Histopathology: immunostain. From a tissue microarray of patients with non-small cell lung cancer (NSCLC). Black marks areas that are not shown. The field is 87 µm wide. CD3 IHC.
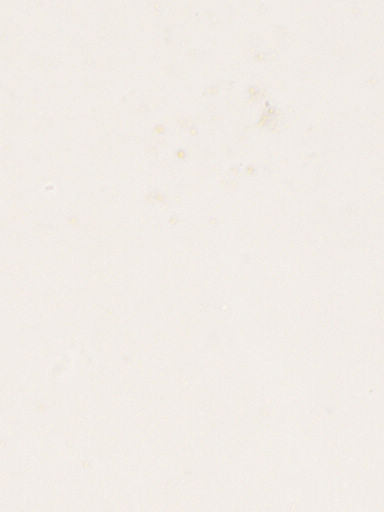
Tissue: background